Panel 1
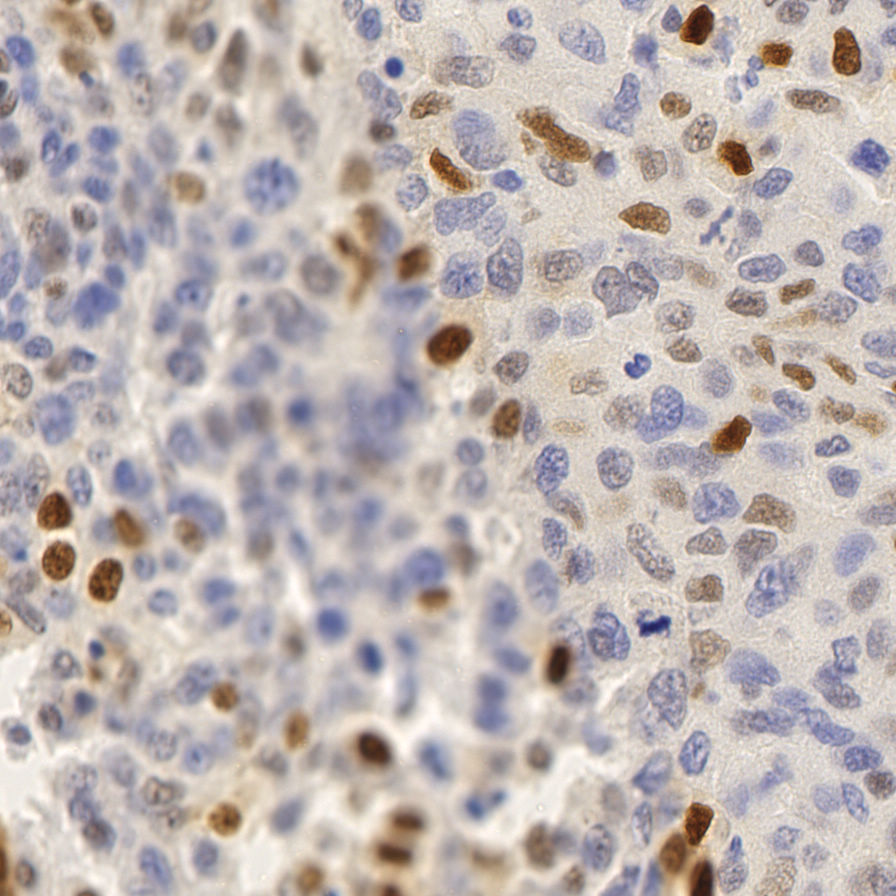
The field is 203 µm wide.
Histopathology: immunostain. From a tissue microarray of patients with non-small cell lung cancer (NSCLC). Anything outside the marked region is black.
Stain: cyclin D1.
{"tissue": "tumor"}
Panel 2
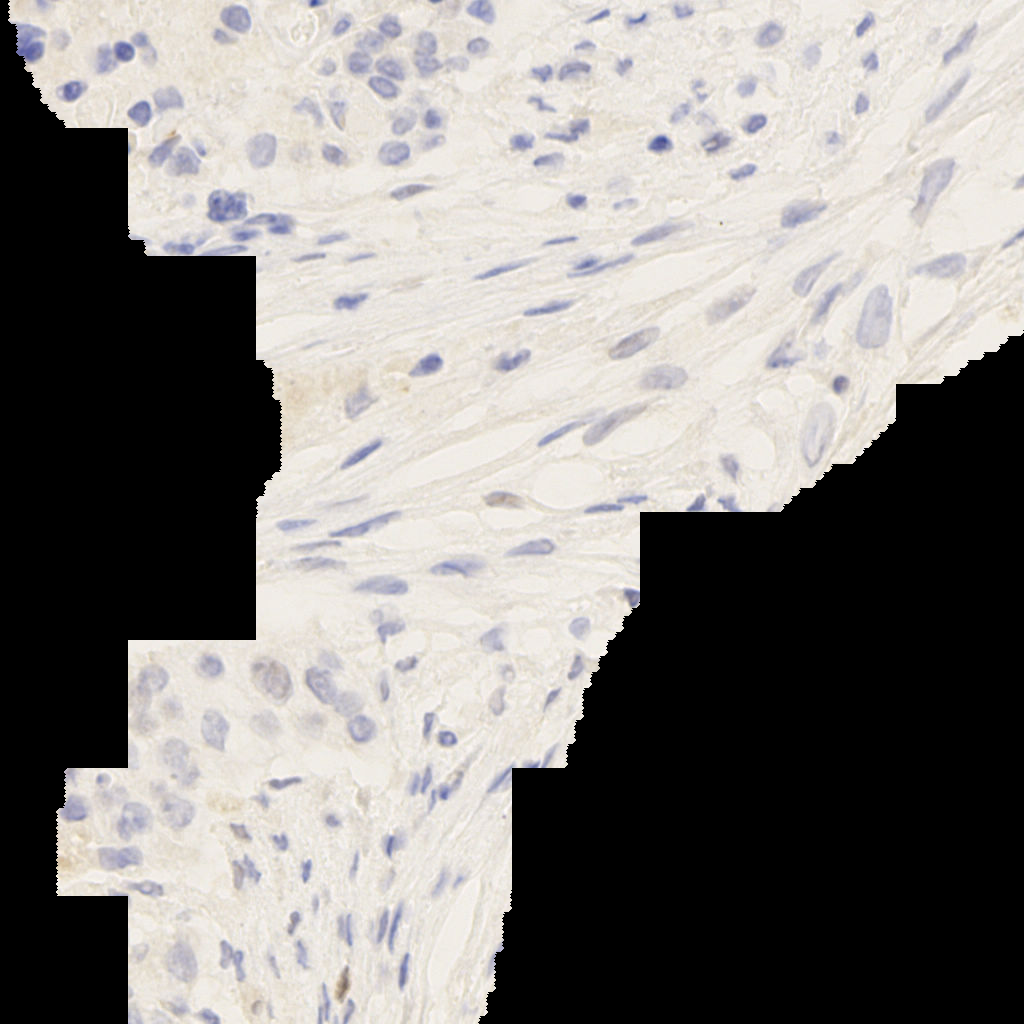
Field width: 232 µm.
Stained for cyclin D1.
{"tissue": "stroma"}
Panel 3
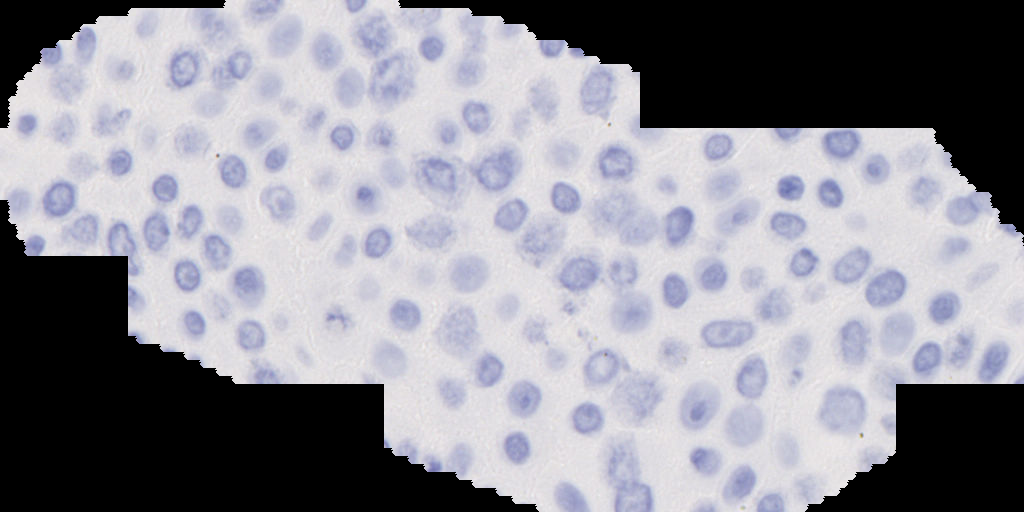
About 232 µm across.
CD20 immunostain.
{"tissue": "tumor"}
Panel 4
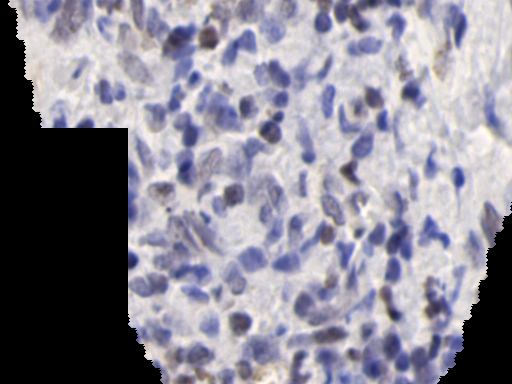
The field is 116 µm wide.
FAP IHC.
{"tissue": "immune cells"}